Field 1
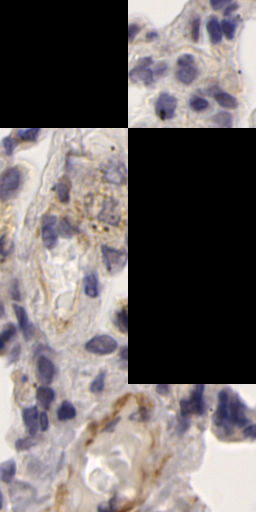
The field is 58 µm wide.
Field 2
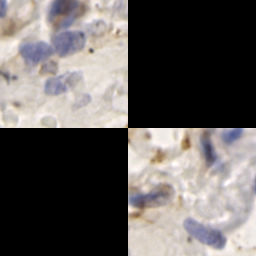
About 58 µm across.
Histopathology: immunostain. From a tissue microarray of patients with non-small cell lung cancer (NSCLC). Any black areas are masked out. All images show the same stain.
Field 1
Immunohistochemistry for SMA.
Alveoli.
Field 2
The field consists mainly of alveoli.